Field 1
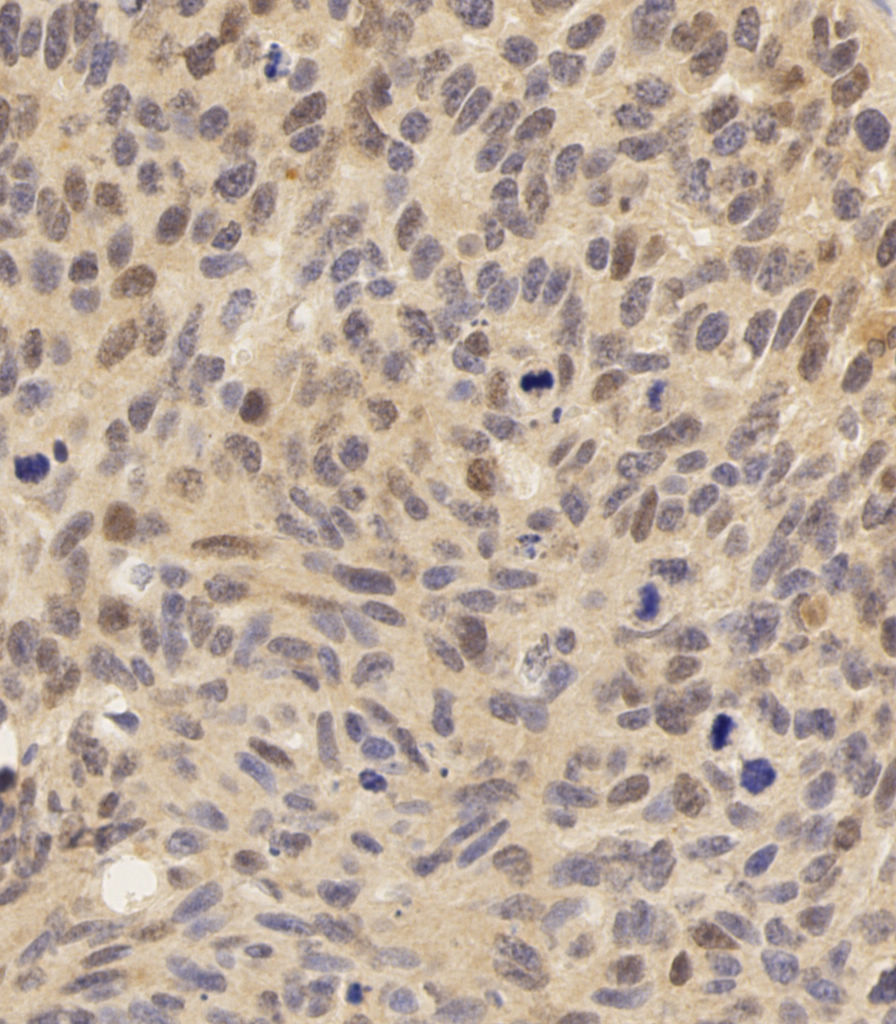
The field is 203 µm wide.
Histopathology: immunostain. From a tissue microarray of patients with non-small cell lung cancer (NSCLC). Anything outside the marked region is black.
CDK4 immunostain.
{"tissue": "tumor"}
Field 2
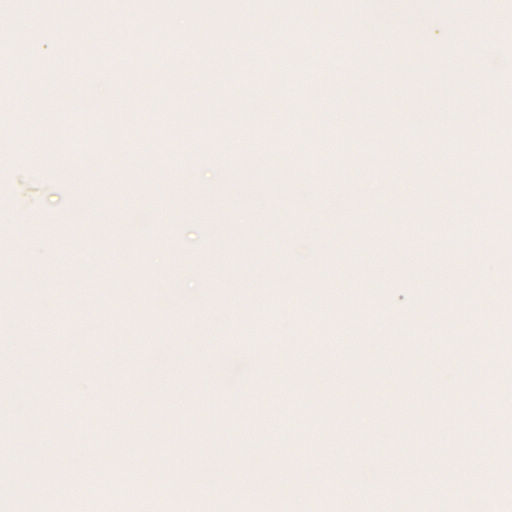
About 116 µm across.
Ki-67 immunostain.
{"tissue": "background"}
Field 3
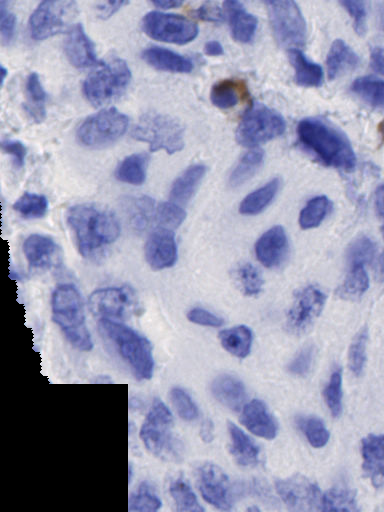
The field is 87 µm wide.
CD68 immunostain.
{"tissue": "tumor"}